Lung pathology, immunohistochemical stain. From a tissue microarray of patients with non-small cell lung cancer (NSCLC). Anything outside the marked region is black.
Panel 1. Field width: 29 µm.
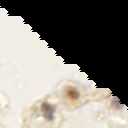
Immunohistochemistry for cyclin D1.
{"tissue": "alveoli"}
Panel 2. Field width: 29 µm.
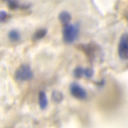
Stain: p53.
{"tissue": "alveoli"}